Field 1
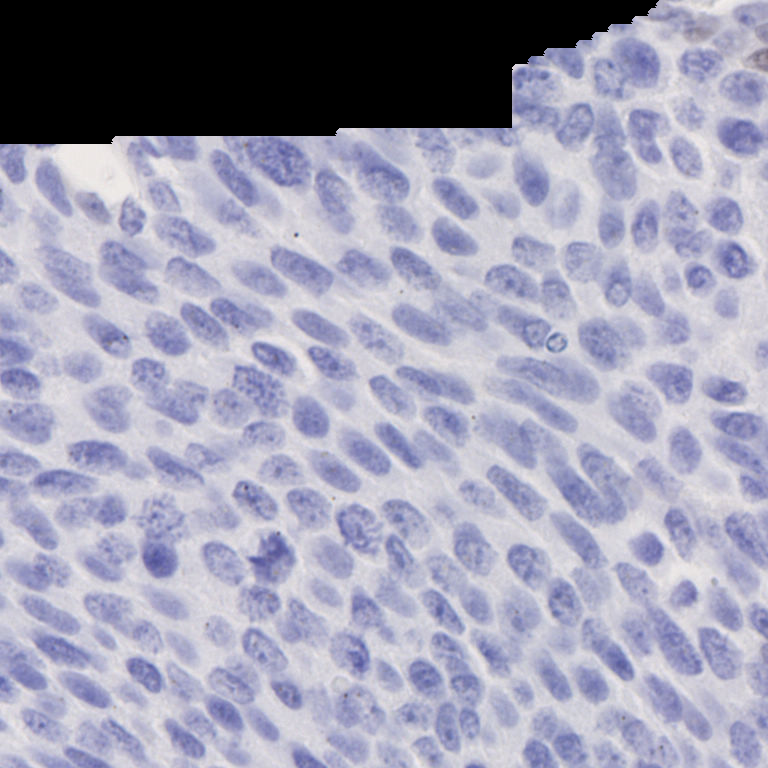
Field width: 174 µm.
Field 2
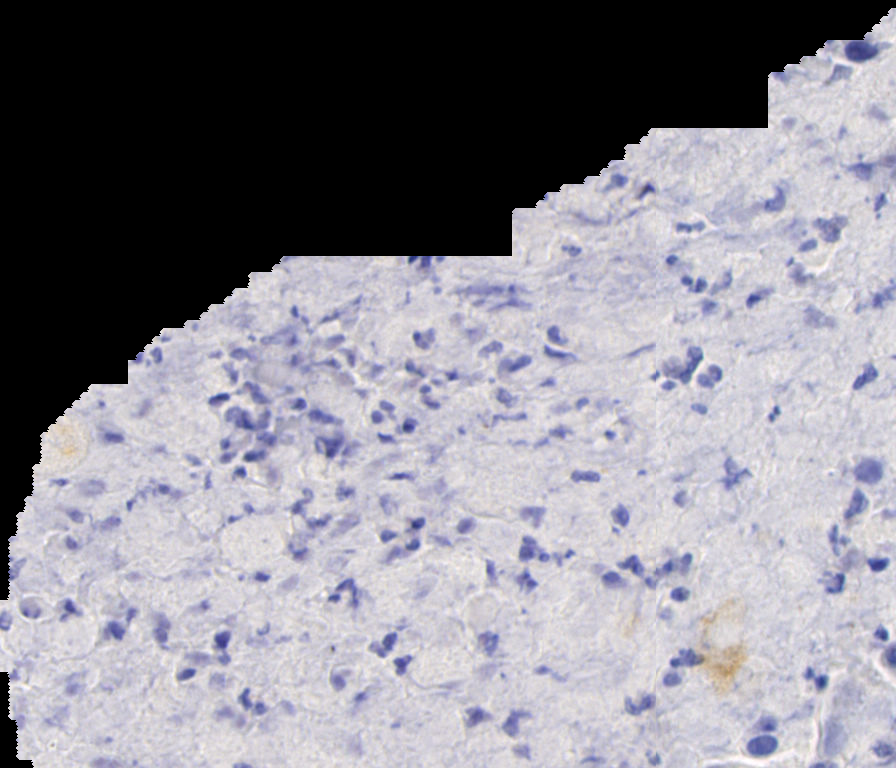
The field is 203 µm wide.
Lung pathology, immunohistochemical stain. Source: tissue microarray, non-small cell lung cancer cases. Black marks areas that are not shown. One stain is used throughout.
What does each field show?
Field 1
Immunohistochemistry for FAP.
Tumor.
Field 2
Stroma.